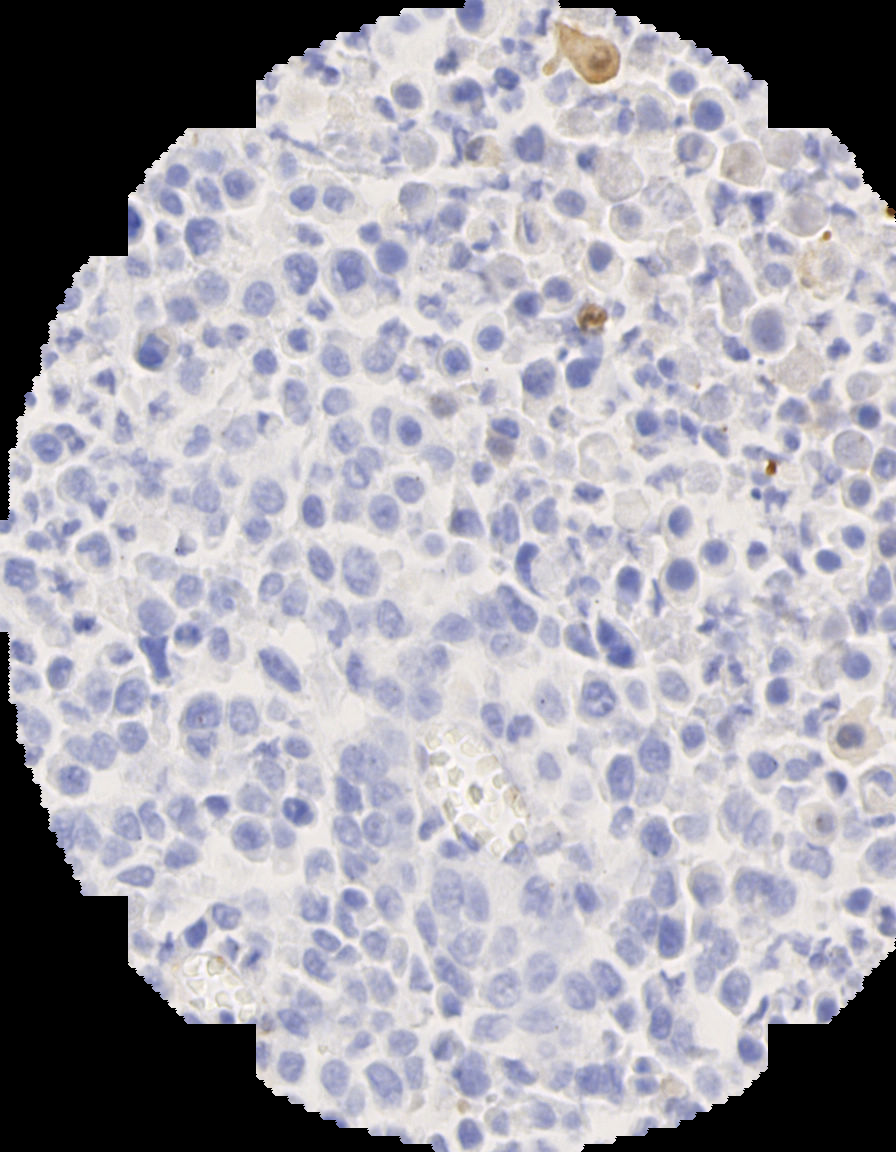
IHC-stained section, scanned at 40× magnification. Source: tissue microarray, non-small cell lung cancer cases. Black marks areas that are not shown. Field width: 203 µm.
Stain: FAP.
The field consists mainly of tumor tissue.